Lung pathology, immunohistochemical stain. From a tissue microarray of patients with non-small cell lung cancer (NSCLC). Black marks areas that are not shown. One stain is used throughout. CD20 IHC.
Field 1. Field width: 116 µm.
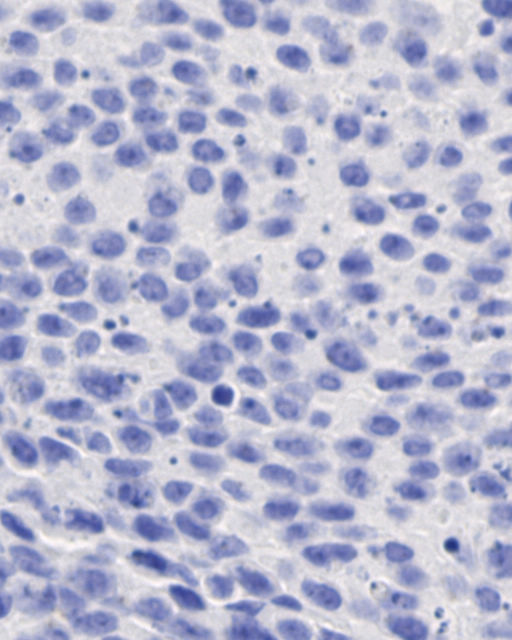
This field shows tumor.
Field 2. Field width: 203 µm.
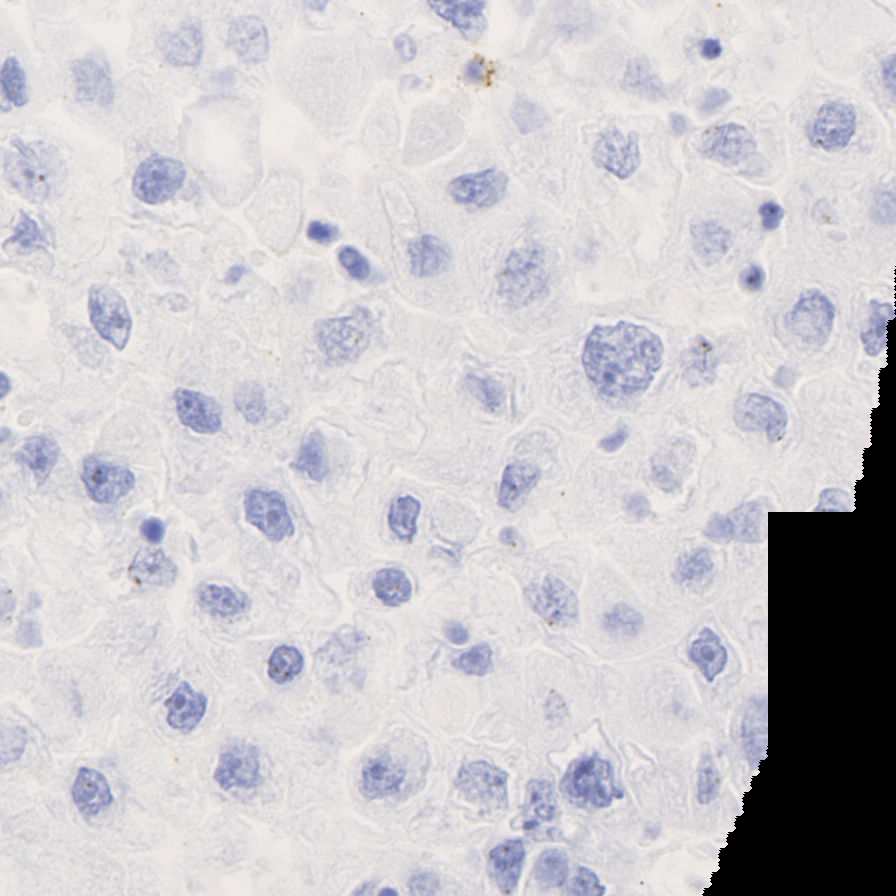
The region was marked as tumor.
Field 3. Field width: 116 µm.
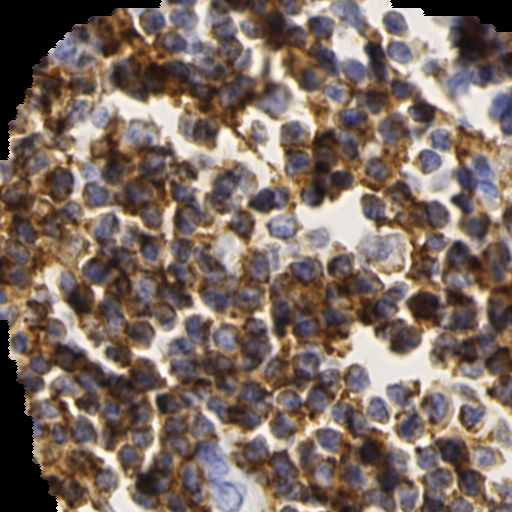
Predominantly immune cells.
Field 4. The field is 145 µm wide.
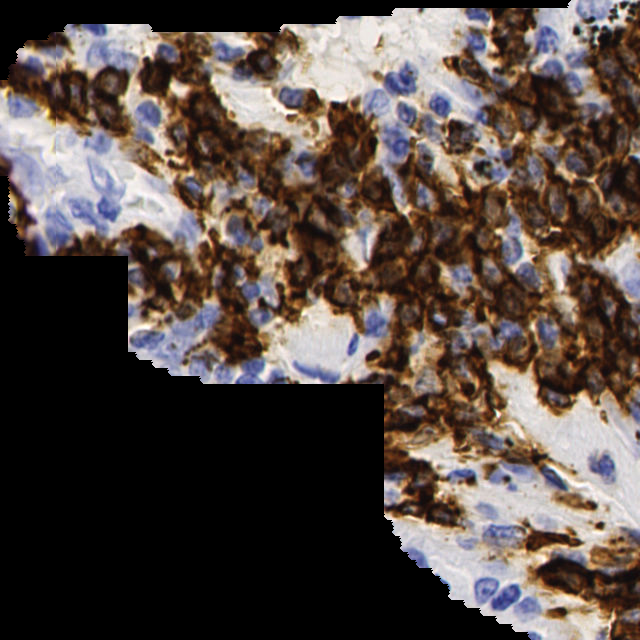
Tissue type: immune cells.